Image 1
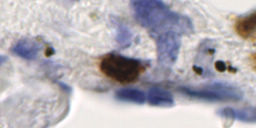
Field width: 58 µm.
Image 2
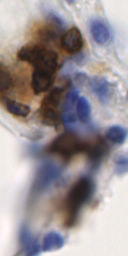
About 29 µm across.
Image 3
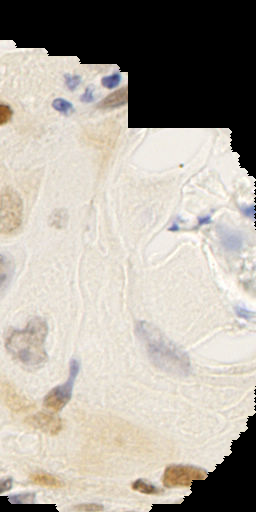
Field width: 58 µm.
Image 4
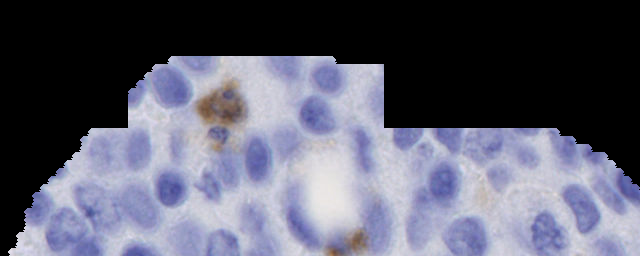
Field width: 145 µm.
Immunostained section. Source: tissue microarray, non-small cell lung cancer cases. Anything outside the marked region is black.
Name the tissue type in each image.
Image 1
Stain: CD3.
Alveoli.
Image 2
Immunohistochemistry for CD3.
Alveoli.
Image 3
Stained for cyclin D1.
Tumor.
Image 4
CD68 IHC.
Tumor.